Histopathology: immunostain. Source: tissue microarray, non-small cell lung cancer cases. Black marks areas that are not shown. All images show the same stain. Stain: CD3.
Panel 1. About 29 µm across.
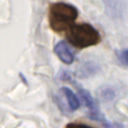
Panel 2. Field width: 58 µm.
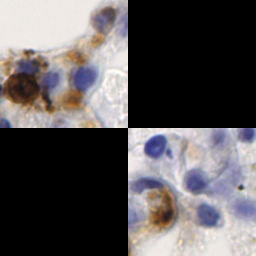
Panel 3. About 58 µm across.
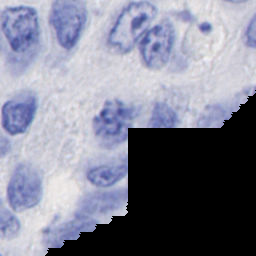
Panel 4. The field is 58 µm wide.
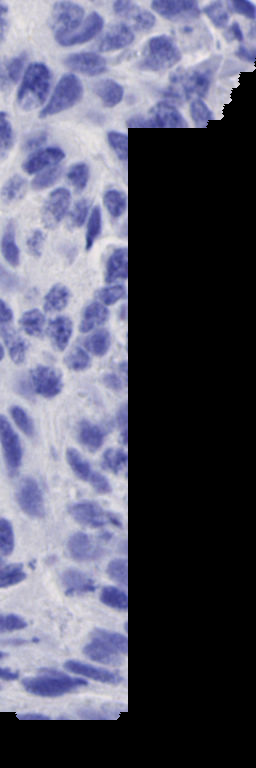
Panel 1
The region was marked as alveoli.
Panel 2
Alveoli.
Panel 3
The field consists mainly of tumor cells.
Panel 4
The field consists mainly of tumor cells.